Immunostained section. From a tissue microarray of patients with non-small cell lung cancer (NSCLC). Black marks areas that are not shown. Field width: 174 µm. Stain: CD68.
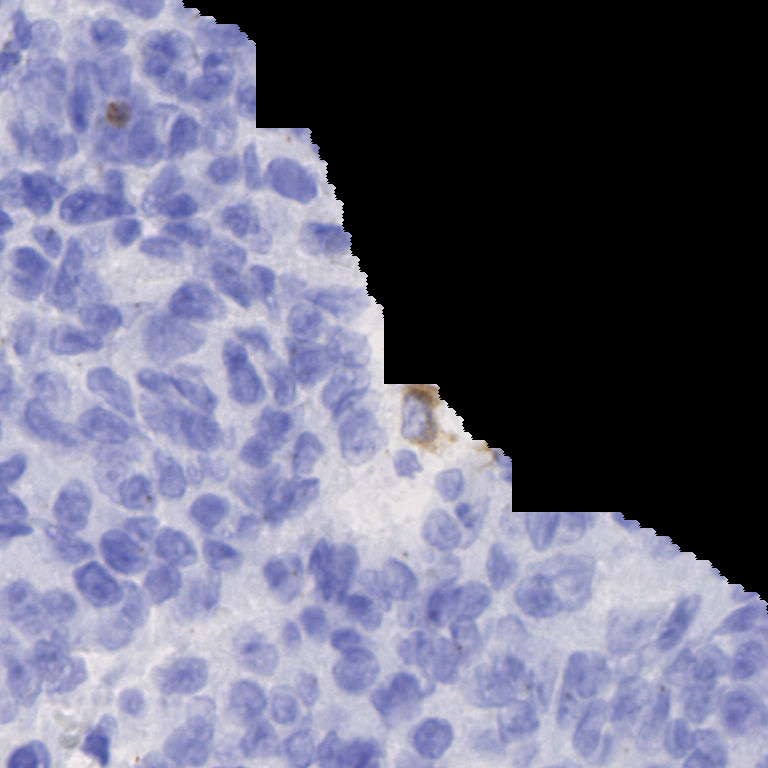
Tumor cells.